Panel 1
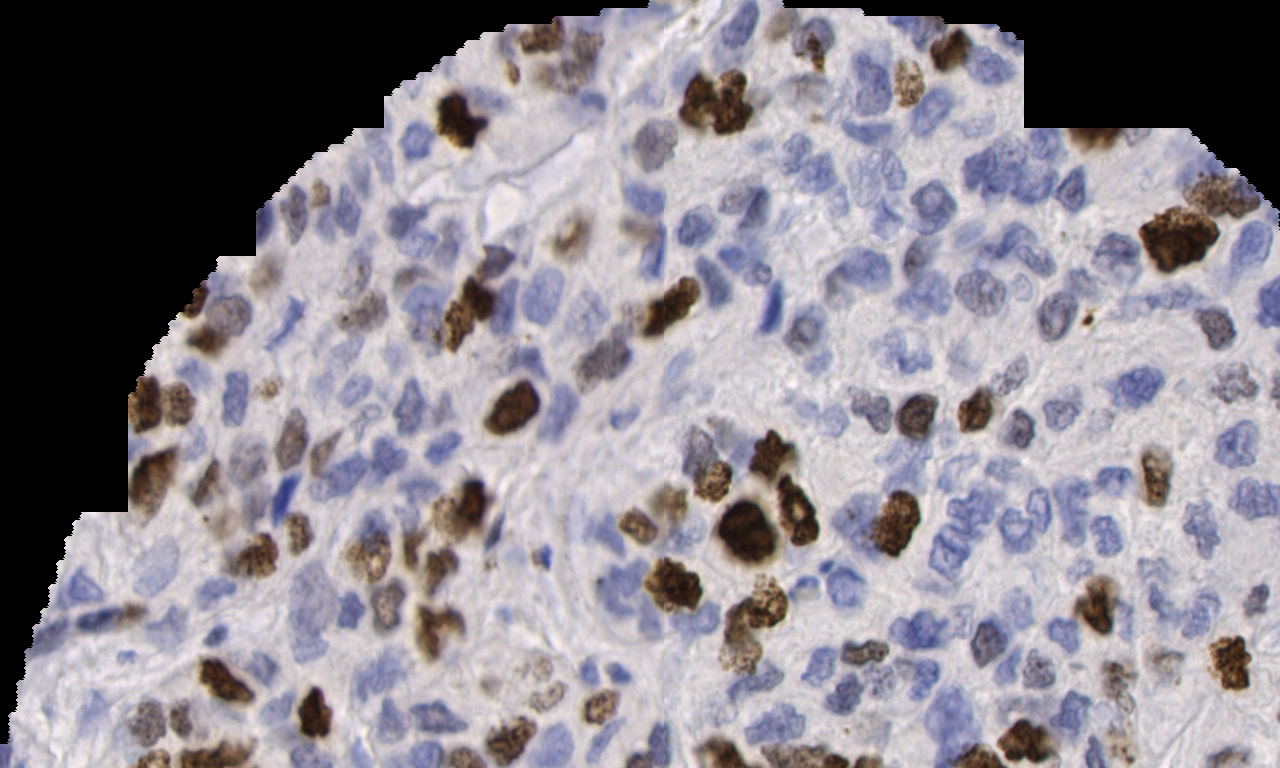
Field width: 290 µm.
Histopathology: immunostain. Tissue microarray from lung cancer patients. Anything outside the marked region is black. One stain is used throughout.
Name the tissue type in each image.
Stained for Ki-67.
Tumor.
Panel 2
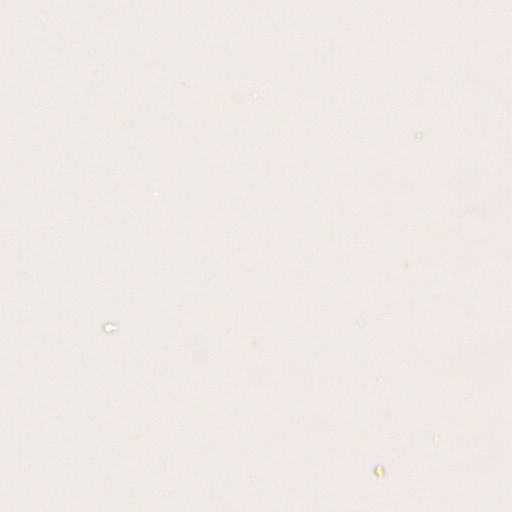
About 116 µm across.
Background.
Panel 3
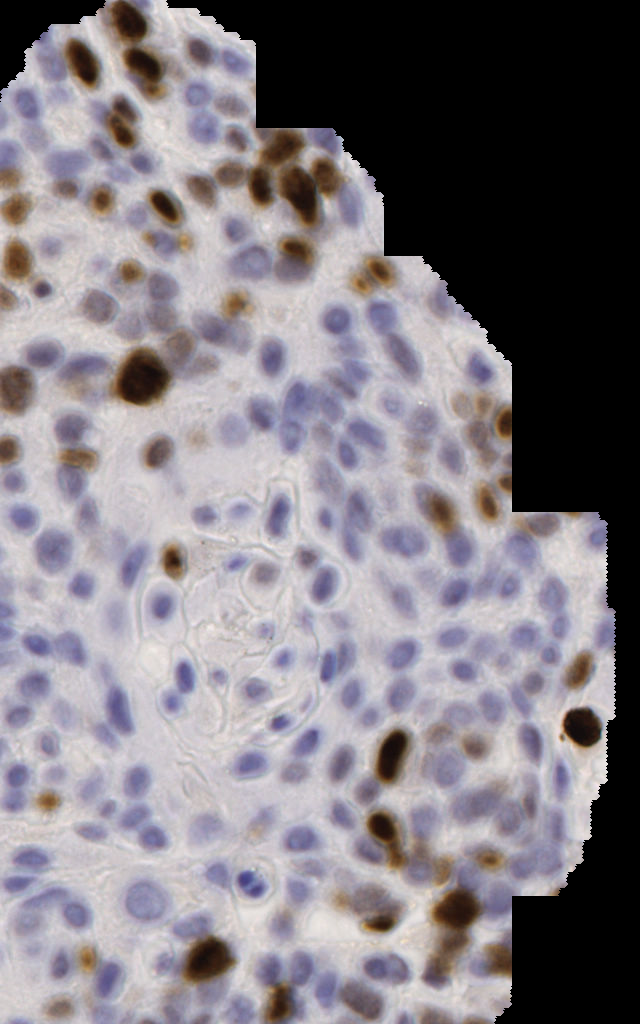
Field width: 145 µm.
Tumor.